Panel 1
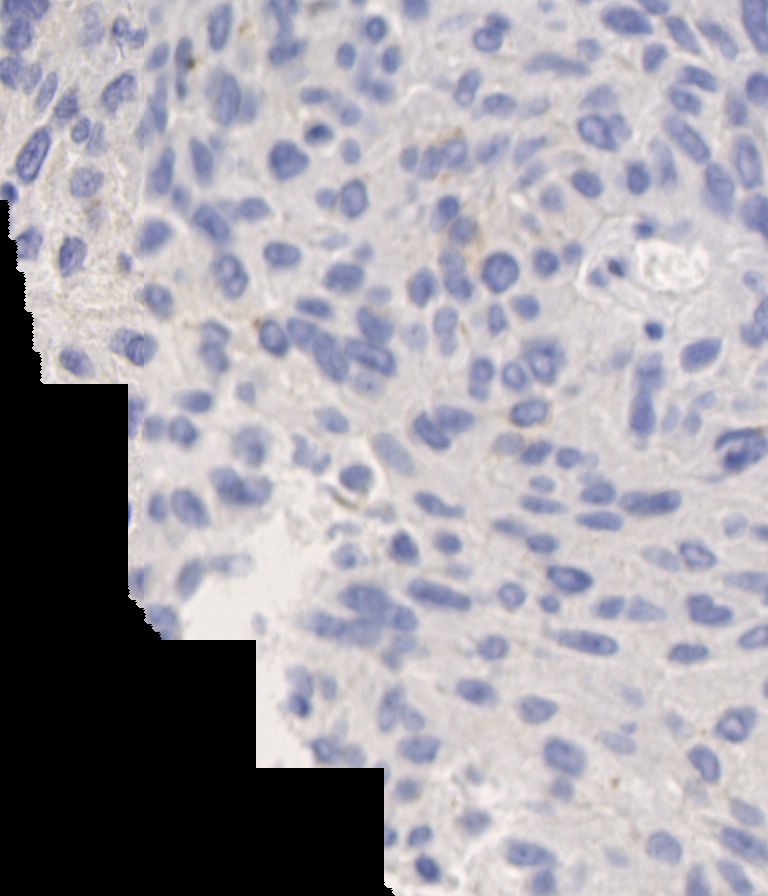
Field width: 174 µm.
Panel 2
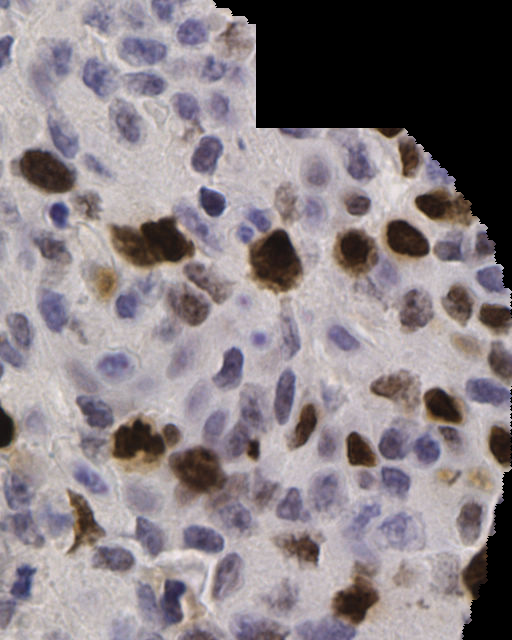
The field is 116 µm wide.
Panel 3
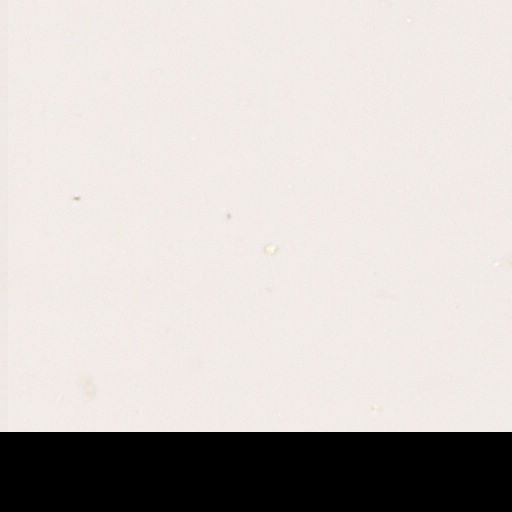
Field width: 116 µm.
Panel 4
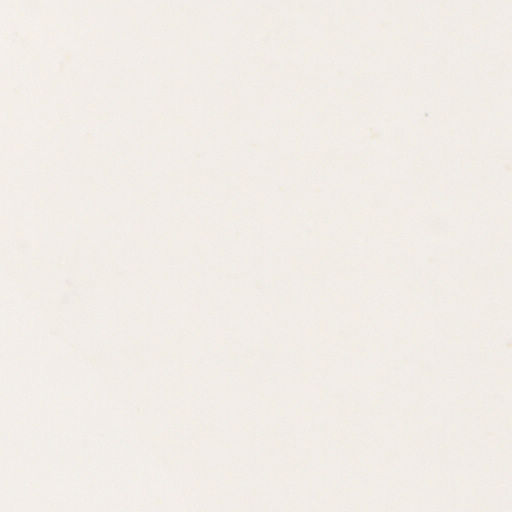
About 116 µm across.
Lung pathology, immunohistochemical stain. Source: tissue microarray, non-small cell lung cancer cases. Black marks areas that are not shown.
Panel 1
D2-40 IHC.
Tissue type: tumor.
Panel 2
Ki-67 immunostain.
This field shows tumor.
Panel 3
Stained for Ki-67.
Background.
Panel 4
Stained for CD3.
Tissue type: background.